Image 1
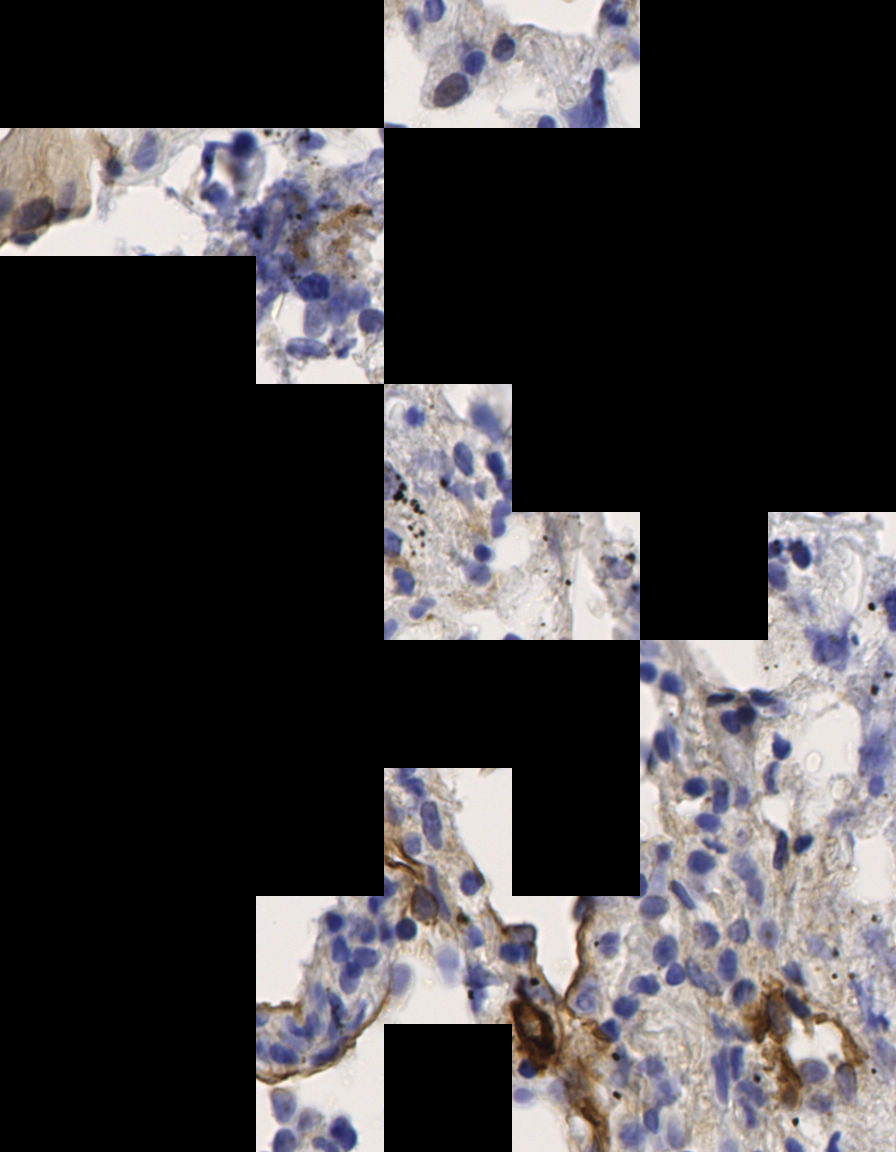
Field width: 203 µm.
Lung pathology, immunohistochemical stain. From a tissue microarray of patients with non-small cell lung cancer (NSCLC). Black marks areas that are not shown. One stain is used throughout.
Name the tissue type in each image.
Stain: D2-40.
Alveoli.
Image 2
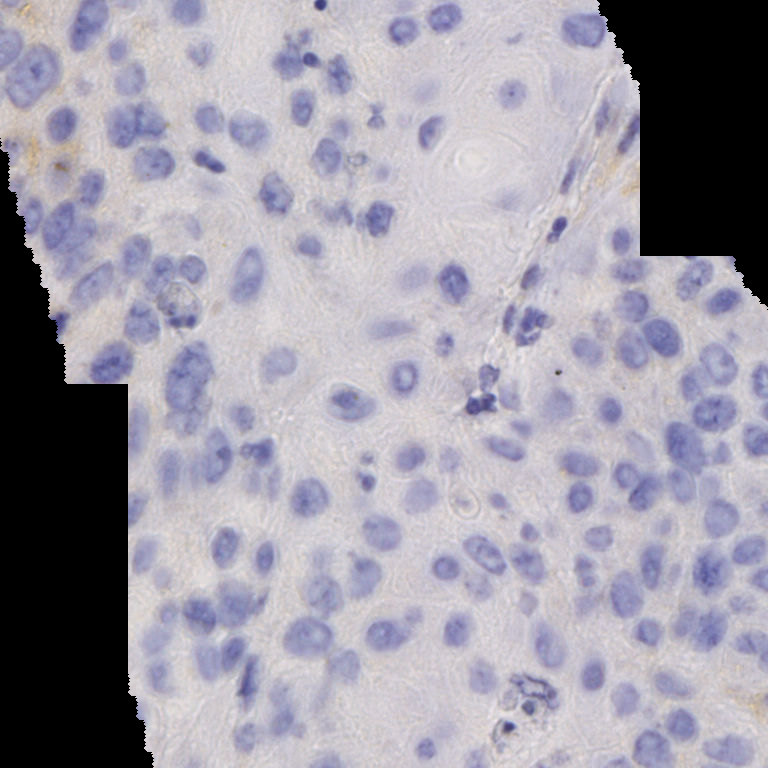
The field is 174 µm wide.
Tumor.
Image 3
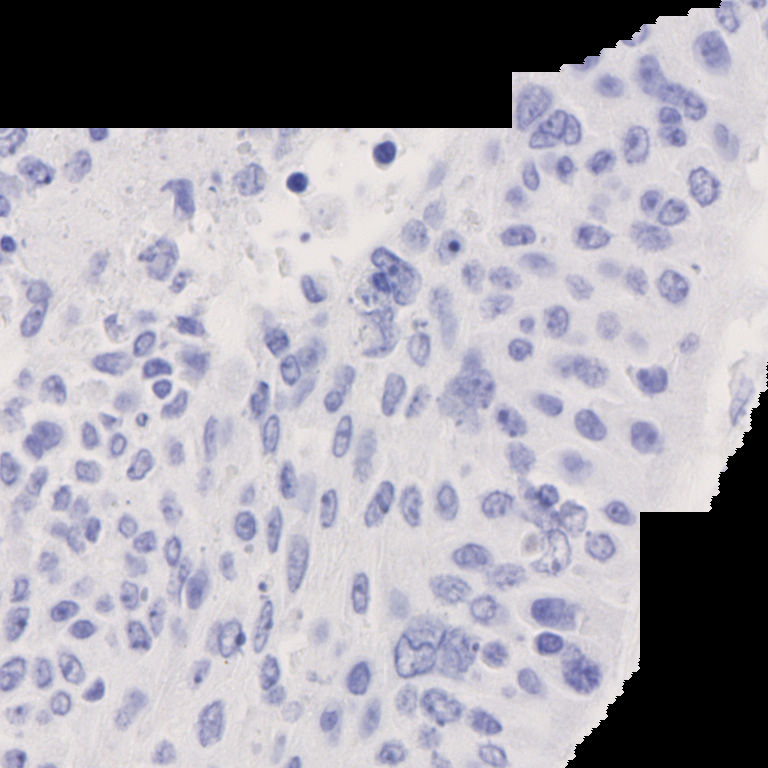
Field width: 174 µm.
Tumor.